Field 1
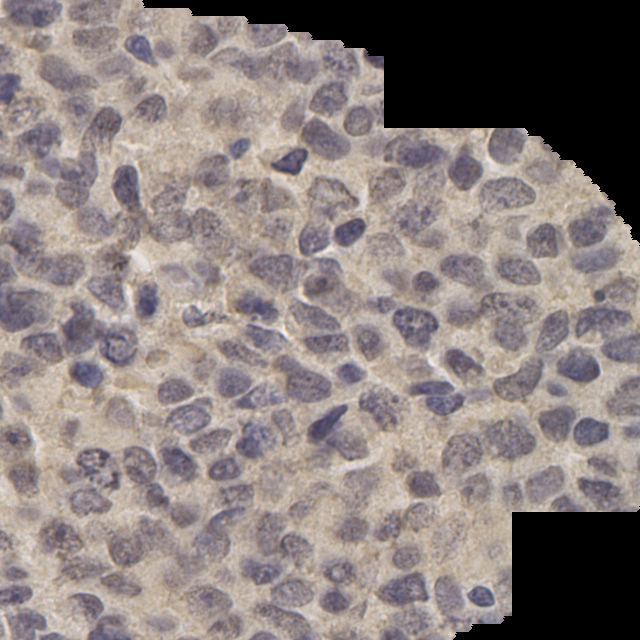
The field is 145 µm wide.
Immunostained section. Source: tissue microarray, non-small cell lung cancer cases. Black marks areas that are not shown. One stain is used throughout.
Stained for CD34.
{"tissue": "tumor"}
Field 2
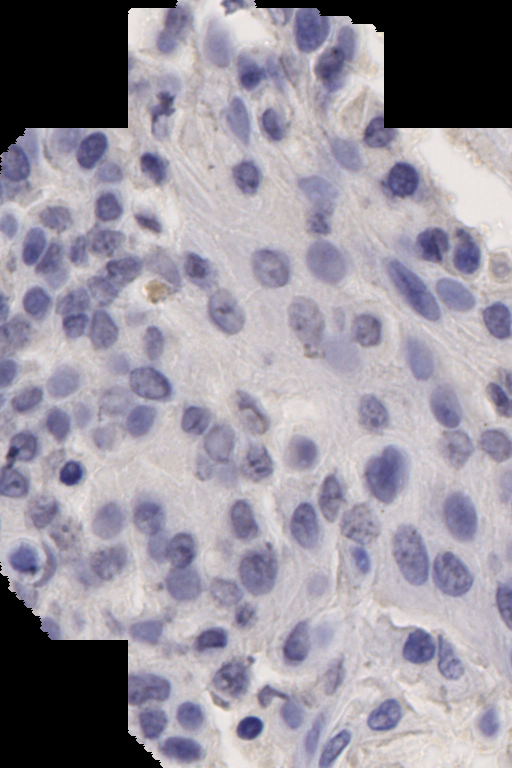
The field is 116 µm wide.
{"tissue": "tumor"}
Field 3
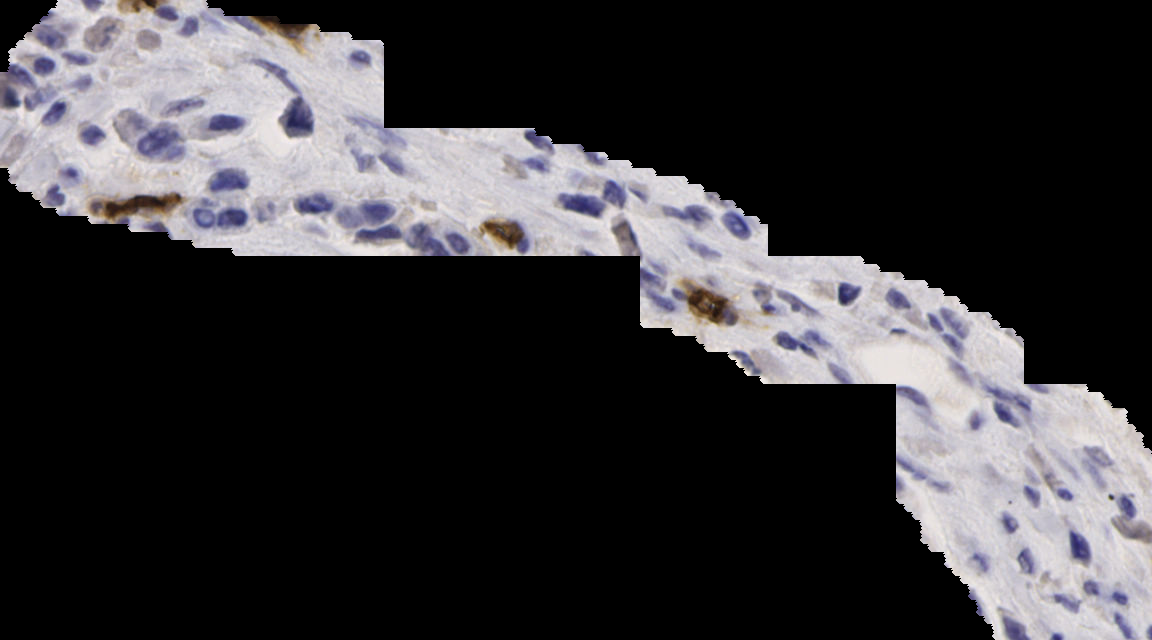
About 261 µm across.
{"tissue": "stroma"}
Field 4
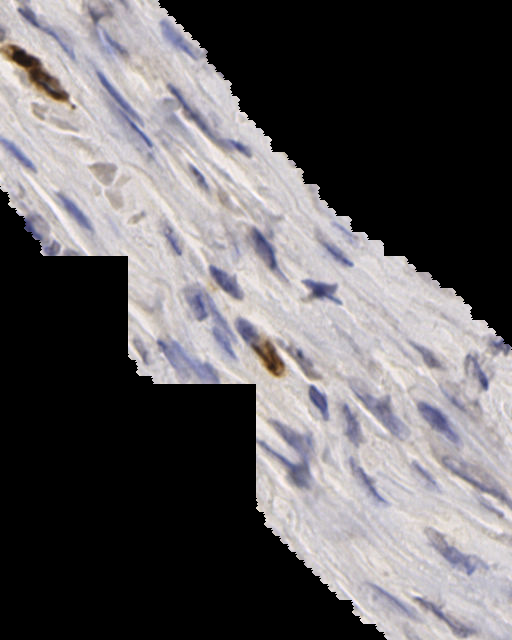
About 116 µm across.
{"tissue": "stroma"}